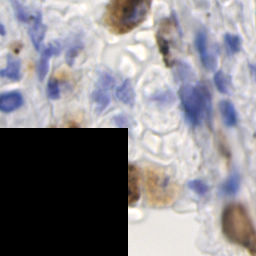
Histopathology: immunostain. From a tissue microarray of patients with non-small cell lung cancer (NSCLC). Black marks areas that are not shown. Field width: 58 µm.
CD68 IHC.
This field shows alveolar tissue.